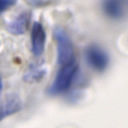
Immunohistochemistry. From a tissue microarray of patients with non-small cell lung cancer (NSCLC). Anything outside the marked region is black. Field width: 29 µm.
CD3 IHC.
Tissue type: alveoli.